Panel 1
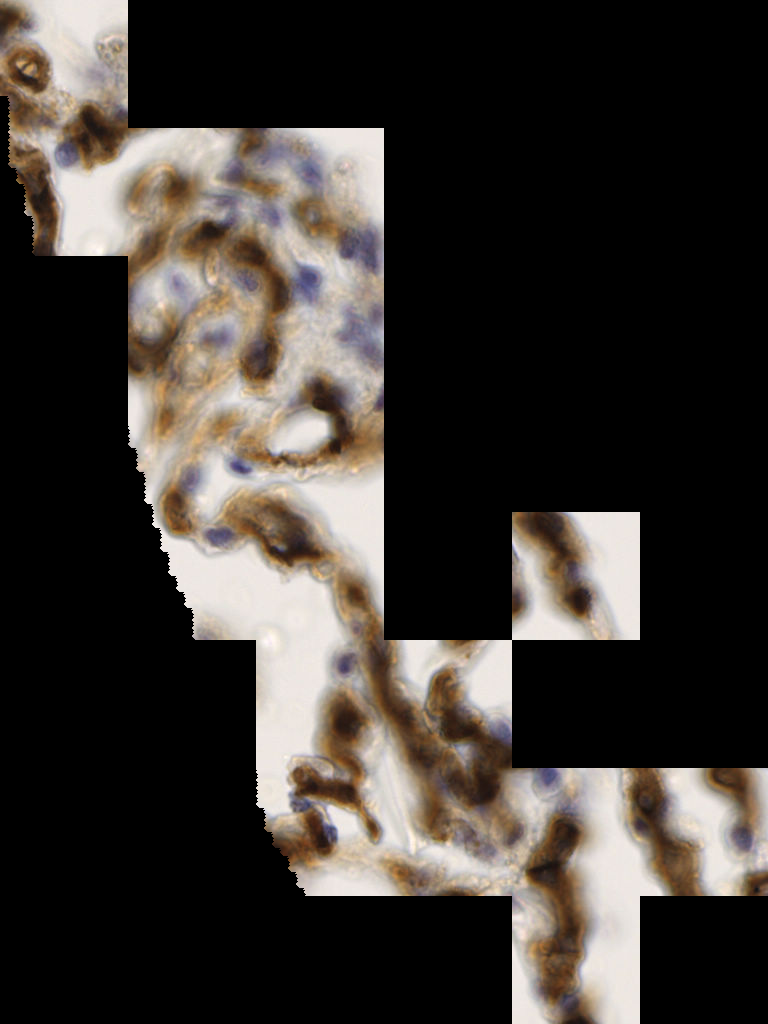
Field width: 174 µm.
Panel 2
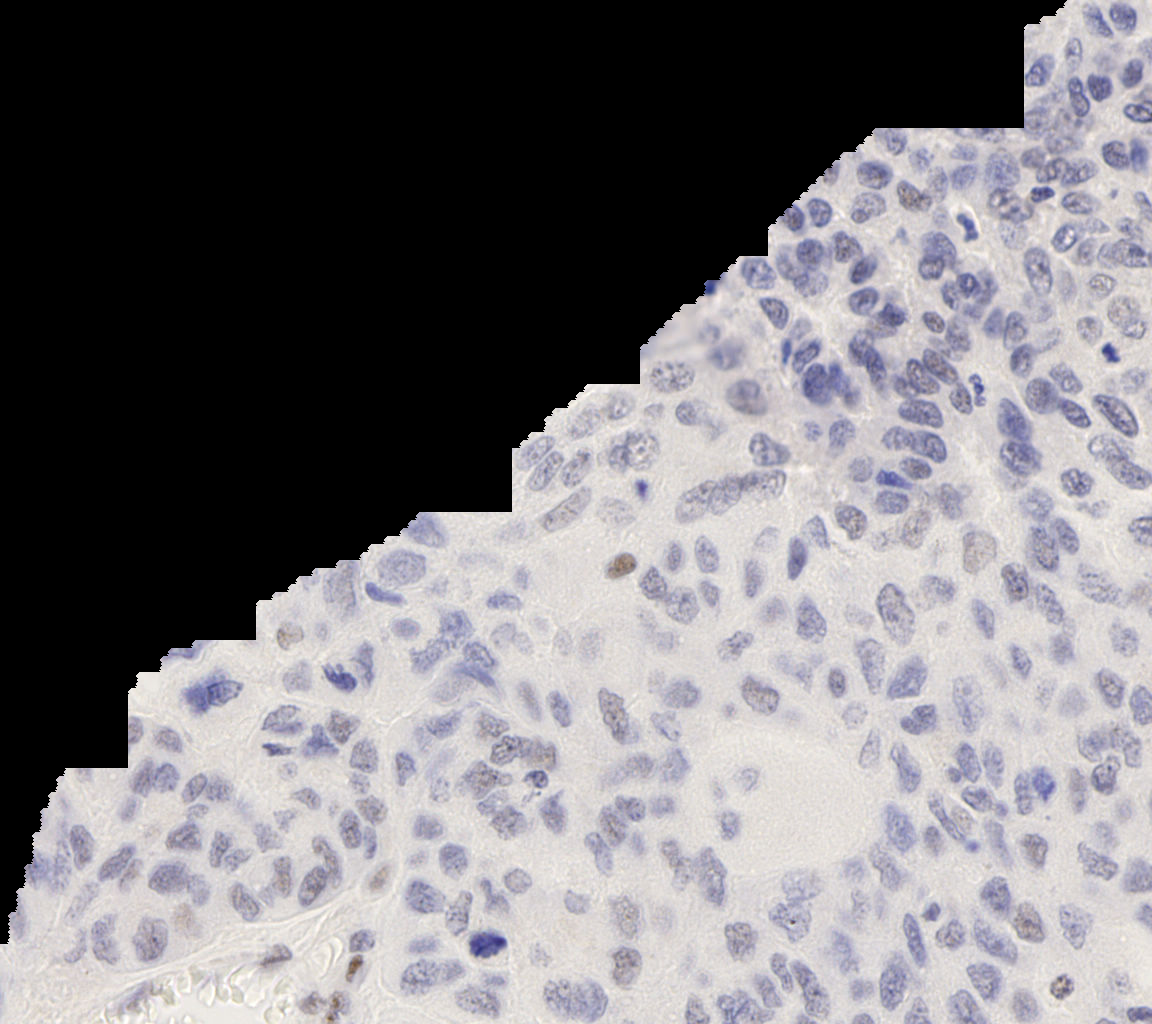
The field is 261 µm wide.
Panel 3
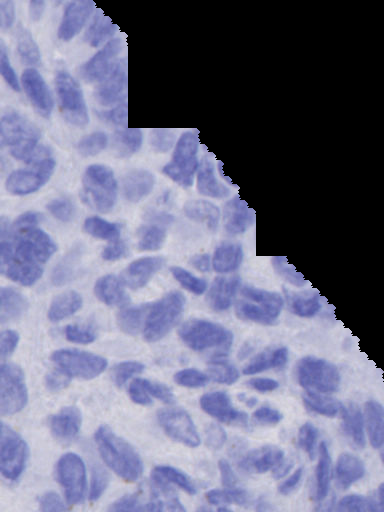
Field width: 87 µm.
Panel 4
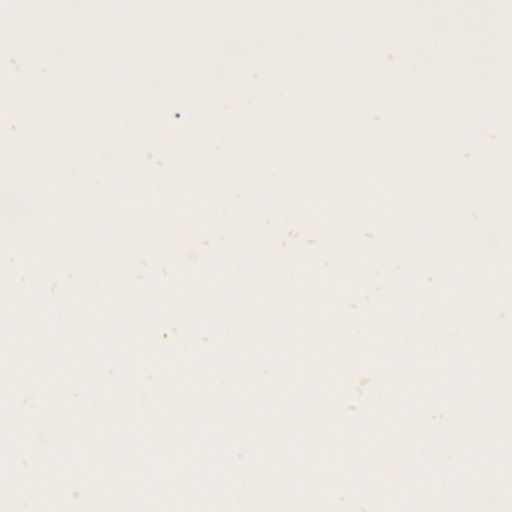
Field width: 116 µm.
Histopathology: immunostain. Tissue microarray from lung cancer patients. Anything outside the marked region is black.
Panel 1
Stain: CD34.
This field shows alveoli.
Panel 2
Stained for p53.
Predominantly tumor tissue.
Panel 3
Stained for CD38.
The field consists mainly of tumor tissue.
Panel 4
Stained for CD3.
Tissue type: background.